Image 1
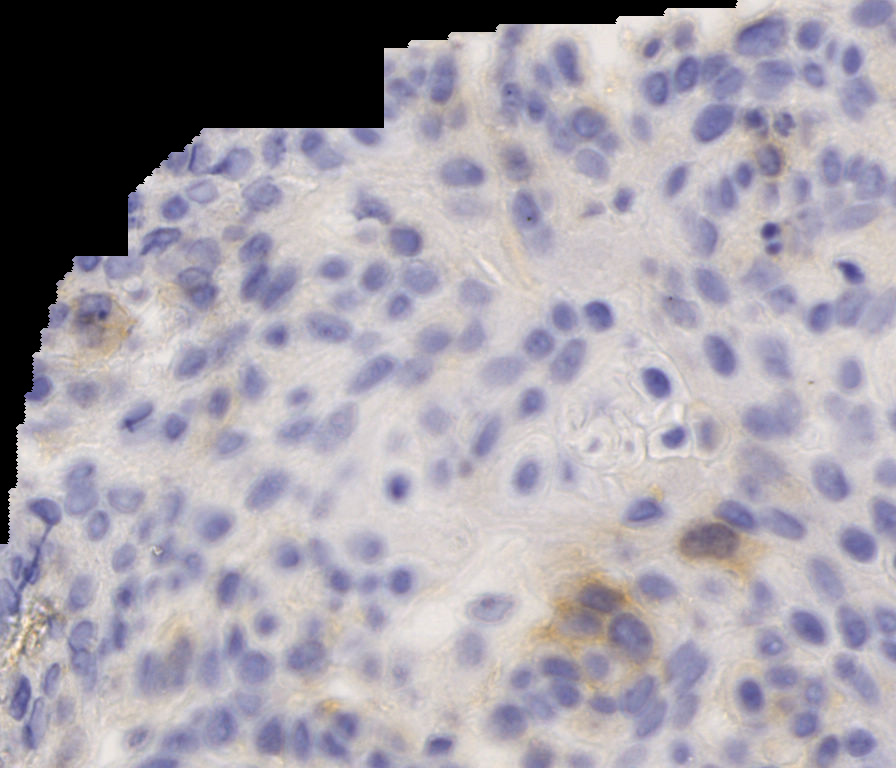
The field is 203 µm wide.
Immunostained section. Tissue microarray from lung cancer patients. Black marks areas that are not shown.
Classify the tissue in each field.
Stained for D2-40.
Tumor cells.
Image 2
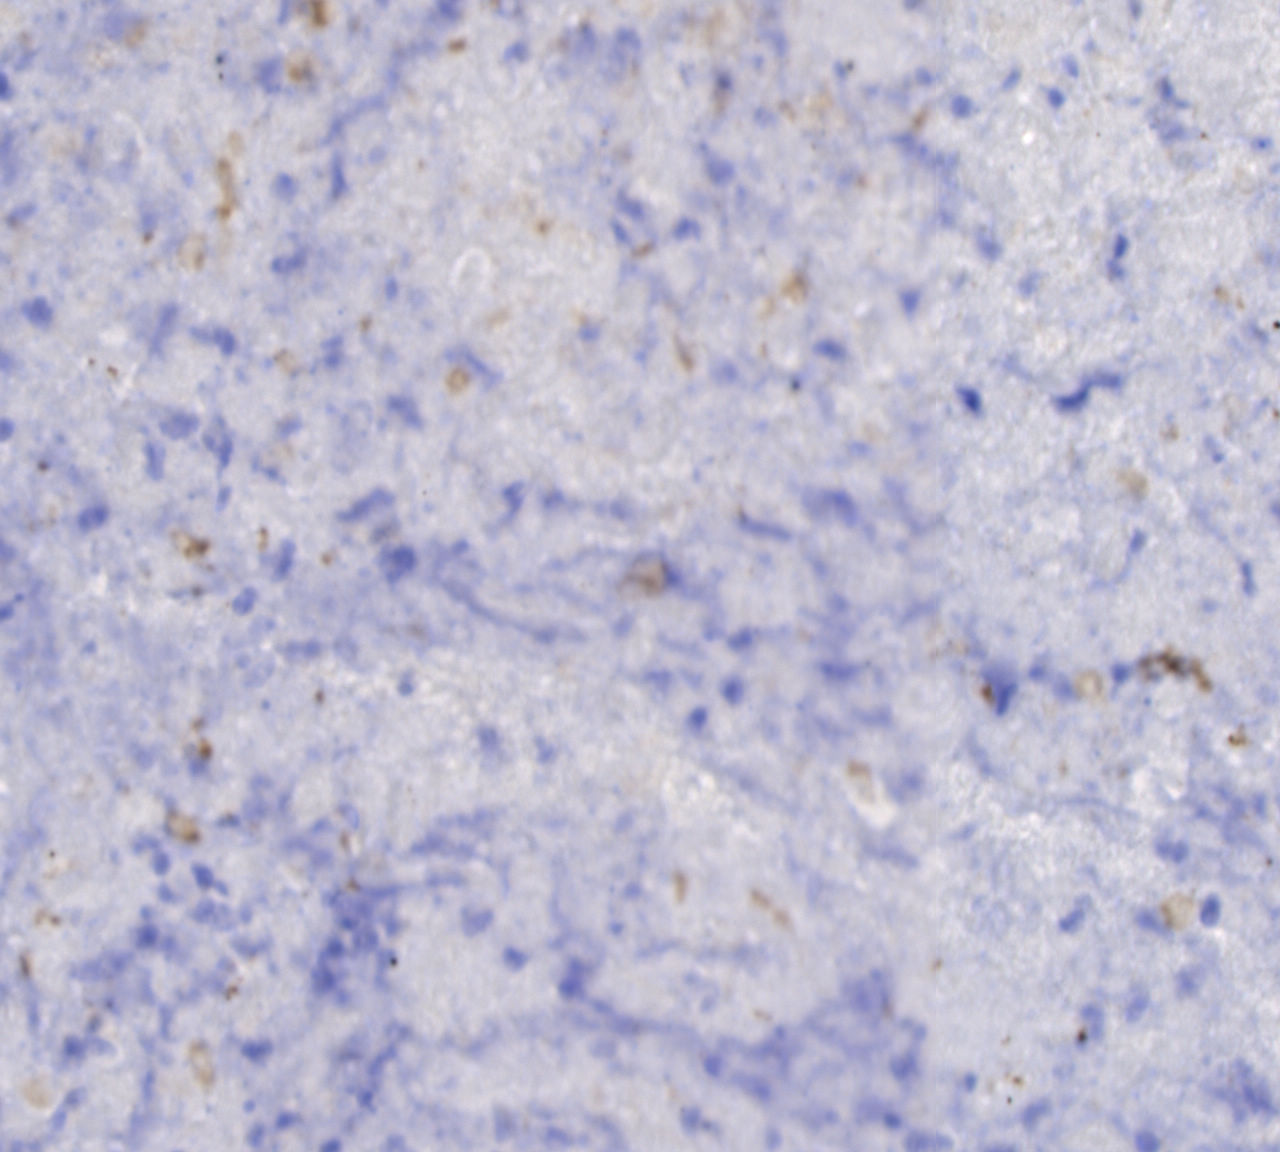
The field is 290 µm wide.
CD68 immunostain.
Necrosis.
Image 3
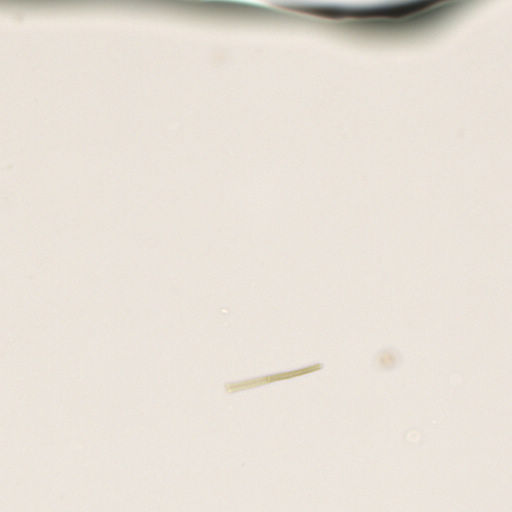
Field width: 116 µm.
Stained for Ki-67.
Background.